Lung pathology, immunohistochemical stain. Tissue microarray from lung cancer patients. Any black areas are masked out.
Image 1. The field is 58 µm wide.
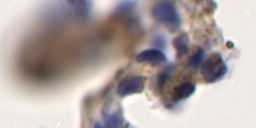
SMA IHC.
Alveolar tissue.
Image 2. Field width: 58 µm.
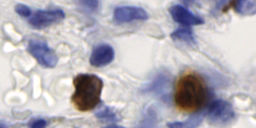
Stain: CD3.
Tissue type: alveolar tissue.
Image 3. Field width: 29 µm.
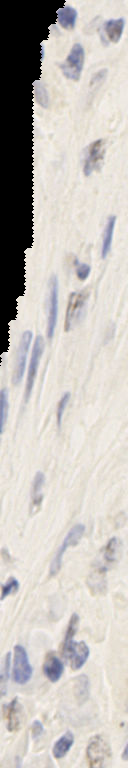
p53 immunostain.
The region was marked as stroma.
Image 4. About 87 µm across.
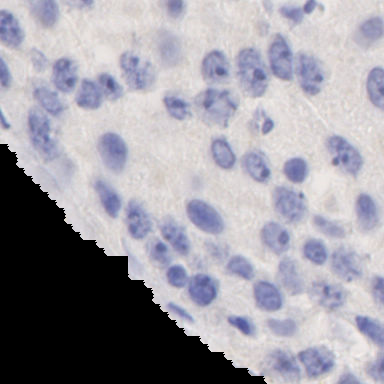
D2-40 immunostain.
The region was marked as tumor.
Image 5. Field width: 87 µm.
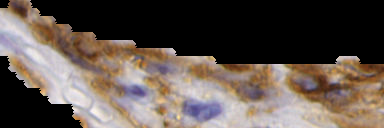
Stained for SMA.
The region was marked as stroma.
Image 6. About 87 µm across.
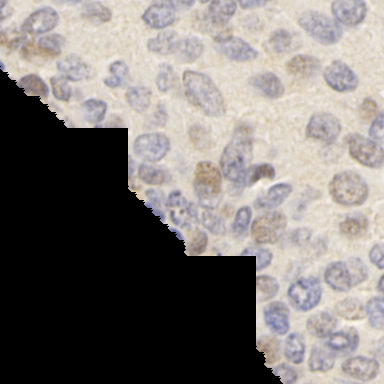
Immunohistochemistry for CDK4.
Predominantly tumor.